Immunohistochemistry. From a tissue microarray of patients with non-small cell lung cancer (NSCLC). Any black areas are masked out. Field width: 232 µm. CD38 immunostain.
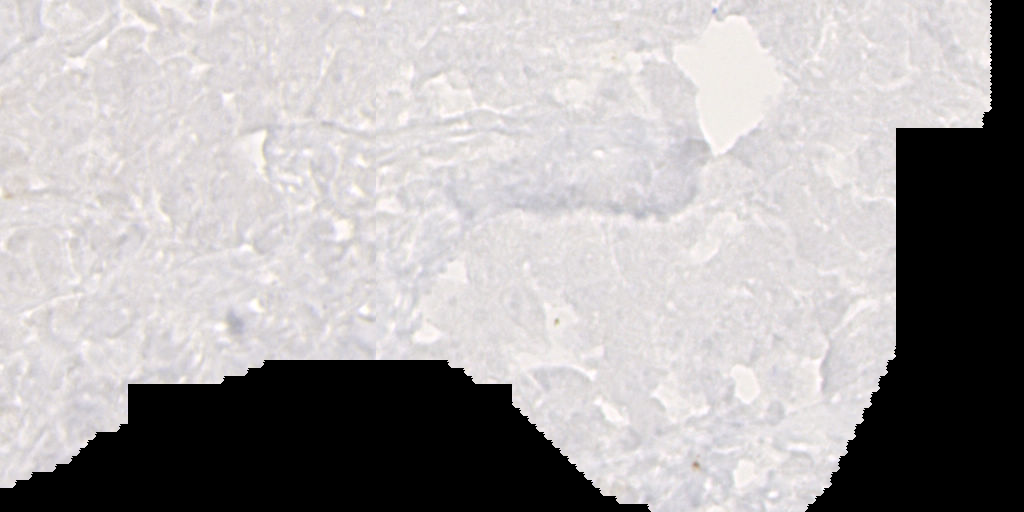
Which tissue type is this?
Necrosis.